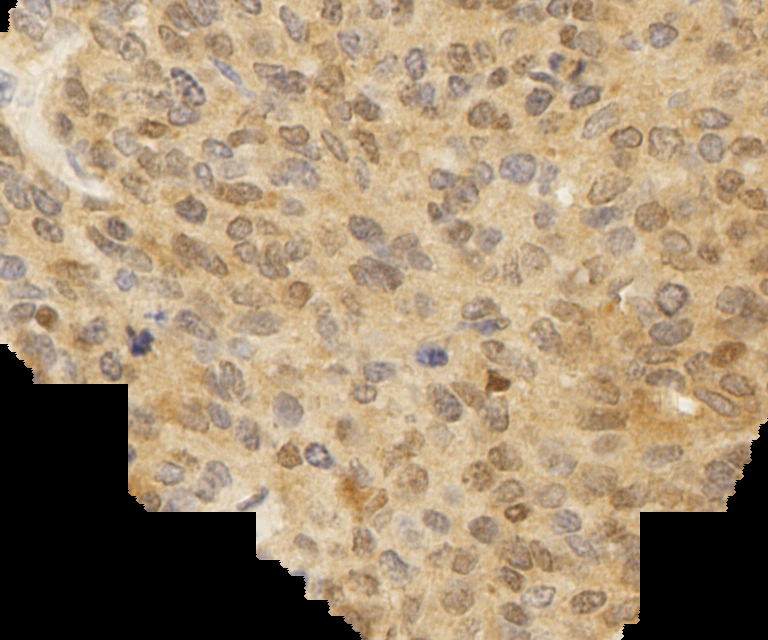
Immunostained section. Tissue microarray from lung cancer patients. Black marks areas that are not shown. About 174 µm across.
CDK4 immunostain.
Tumor tissue.